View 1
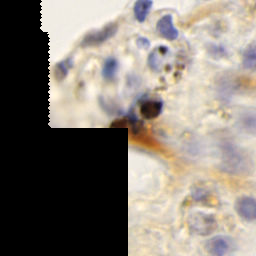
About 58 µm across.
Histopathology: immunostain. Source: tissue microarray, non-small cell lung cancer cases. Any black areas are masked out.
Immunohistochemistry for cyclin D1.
{"tissue": "alveoli"}
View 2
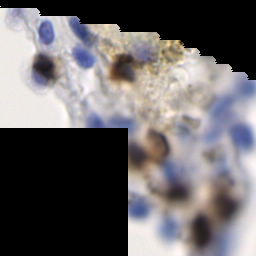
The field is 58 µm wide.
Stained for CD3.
{"tissue": "alveoli"}
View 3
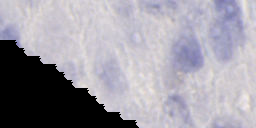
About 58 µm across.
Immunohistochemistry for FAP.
{"tissue": "stroma"}
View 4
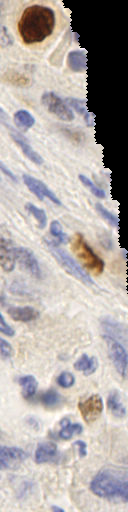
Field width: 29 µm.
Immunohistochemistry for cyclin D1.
{"tissue": "tumor"}